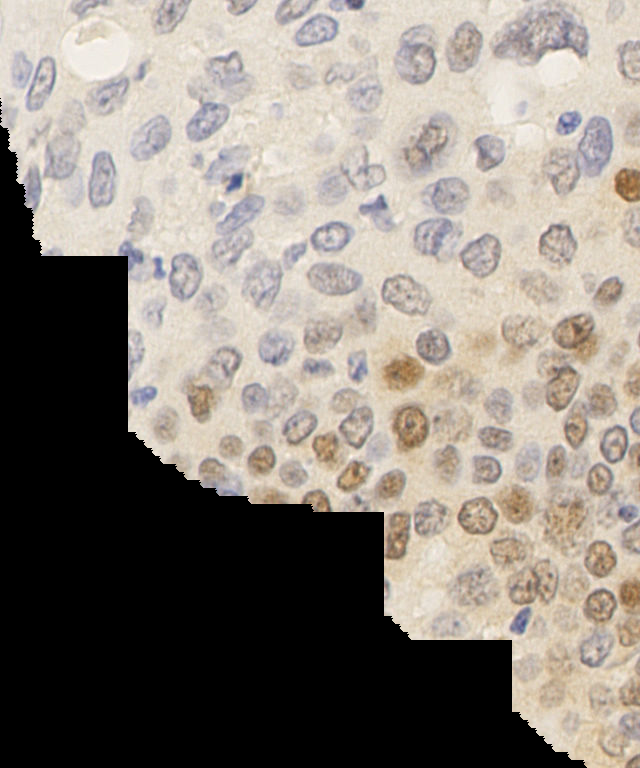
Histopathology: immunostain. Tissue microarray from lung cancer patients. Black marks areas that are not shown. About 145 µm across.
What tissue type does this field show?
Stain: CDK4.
Tumor.